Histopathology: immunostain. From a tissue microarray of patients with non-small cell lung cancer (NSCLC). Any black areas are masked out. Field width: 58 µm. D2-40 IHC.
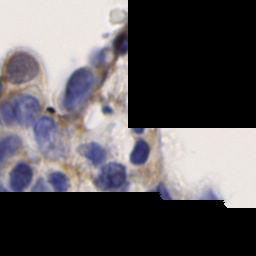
Alveoli.